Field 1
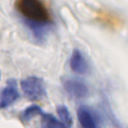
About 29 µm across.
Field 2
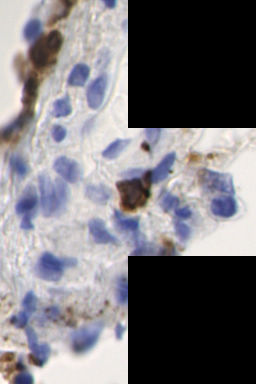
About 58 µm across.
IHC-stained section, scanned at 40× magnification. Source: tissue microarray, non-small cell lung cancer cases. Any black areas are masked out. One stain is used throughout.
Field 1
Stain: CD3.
This field shows alveoli.
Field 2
The field consists mainly of alveoli.